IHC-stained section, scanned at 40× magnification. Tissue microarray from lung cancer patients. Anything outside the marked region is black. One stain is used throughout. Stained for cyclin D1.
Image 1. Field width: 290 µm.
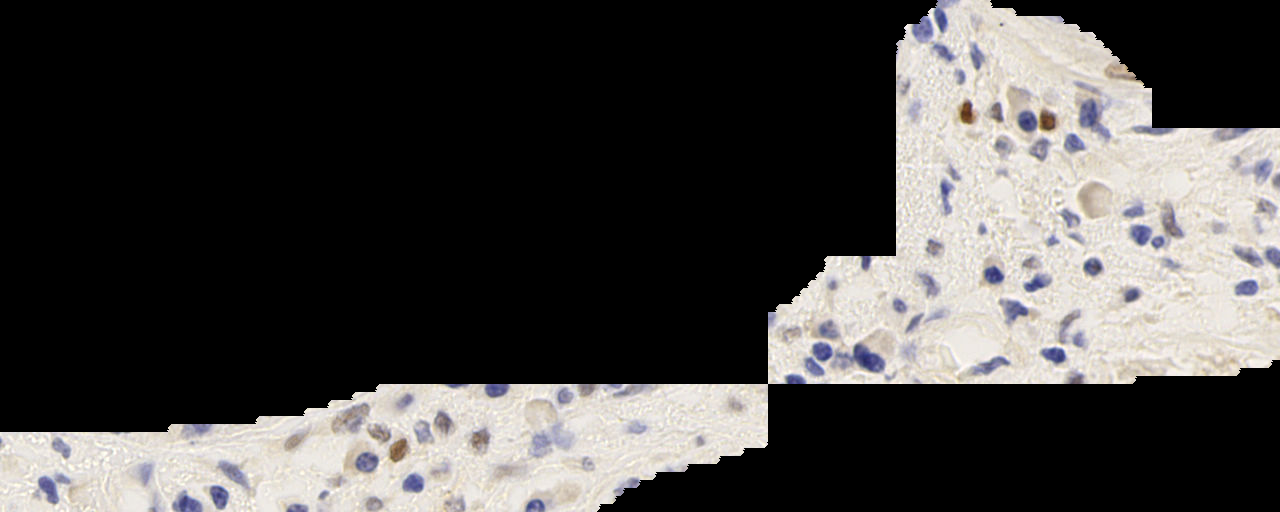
Tissue: stroma
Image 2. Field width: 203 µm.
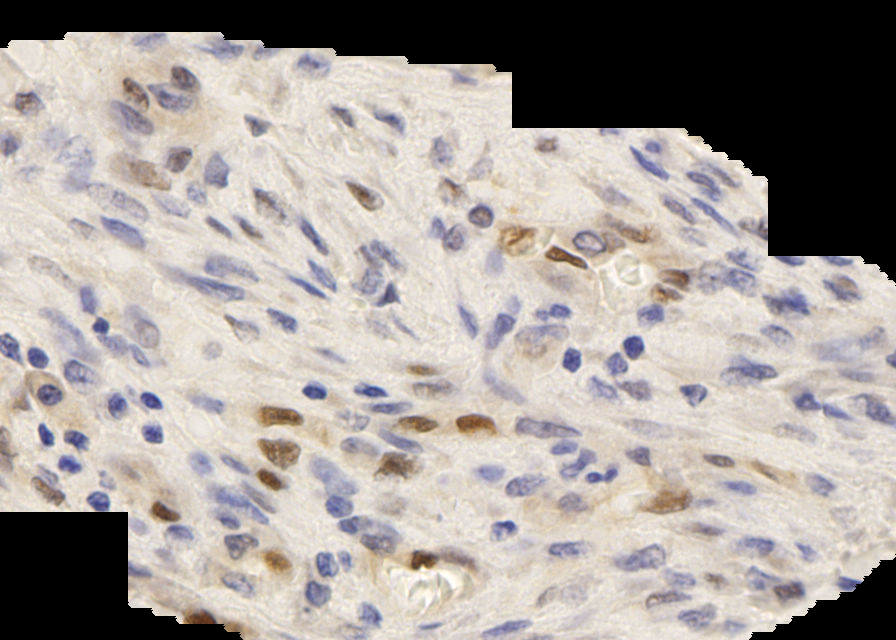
Tissue: stroma
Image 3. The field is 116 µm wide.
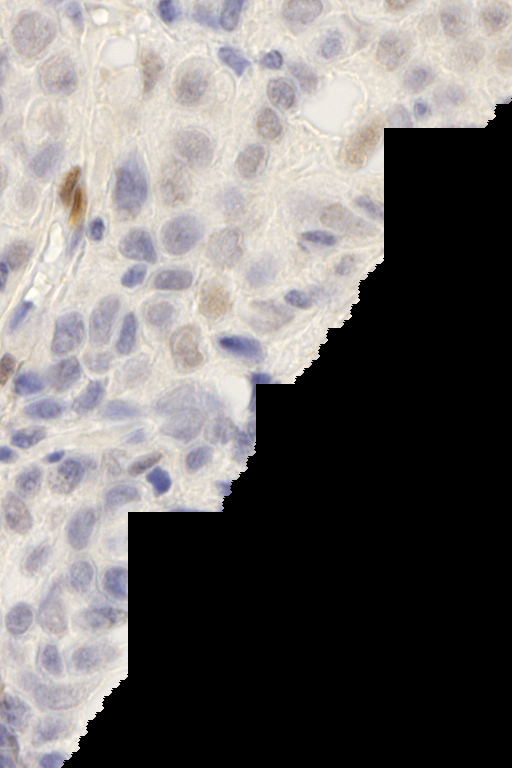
Tissue: tumor